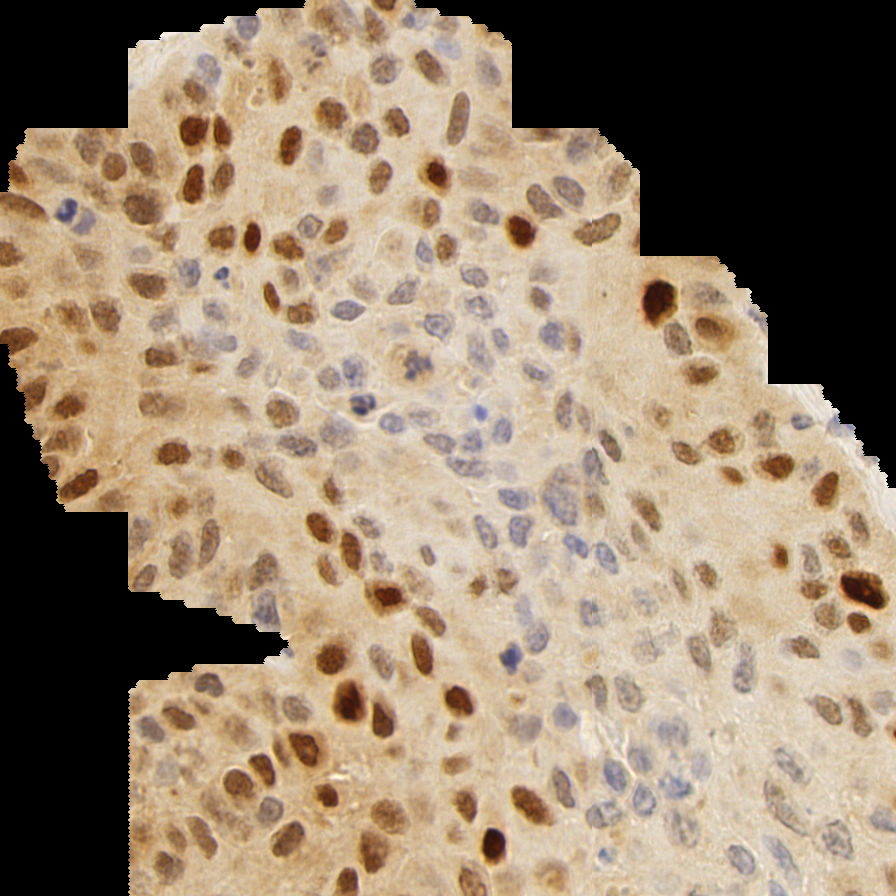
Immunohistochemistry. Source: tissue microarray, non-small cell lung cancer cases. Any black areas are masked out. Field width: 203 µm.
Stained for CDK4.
The region was marked as tumor.